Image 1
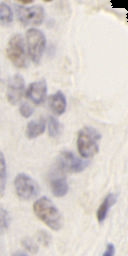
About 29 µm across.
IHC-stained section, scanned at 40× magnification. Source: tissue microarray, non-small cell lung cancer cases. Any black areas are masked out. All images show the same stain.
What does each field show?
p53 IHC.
Tumor tissue.
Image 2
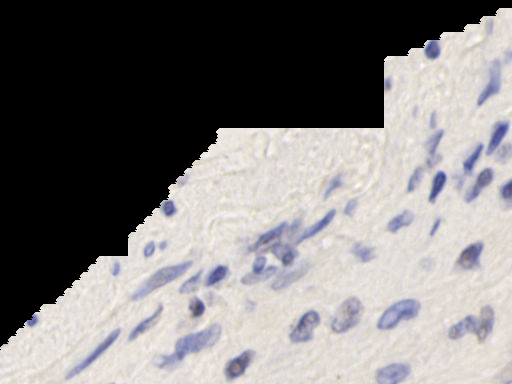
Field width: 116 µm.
Stromal tissue.
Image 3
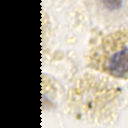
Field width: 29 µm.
Alveolar tissue.
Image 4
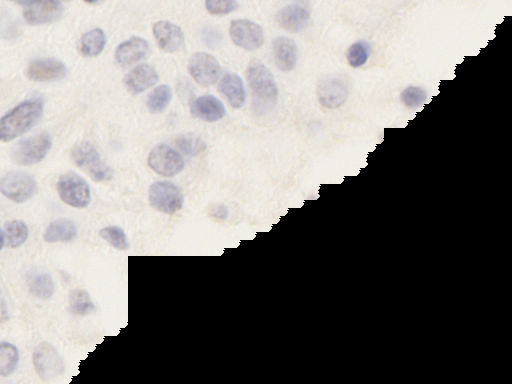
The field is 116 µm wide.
Tumor tissue.